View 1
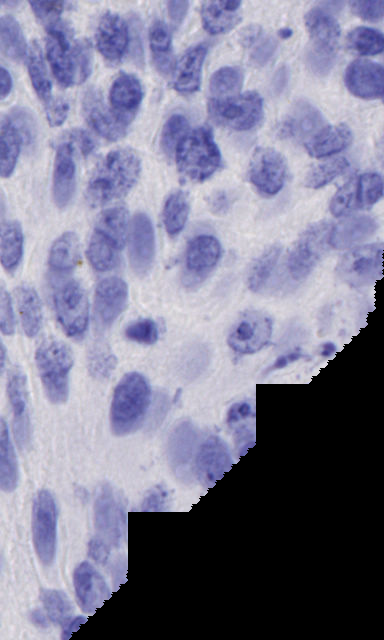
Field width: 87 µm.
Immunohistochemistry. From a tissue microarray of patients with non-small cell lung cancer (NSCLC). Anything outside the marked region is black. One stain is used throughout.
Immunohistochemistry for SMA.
The field consists mainly of tumor.
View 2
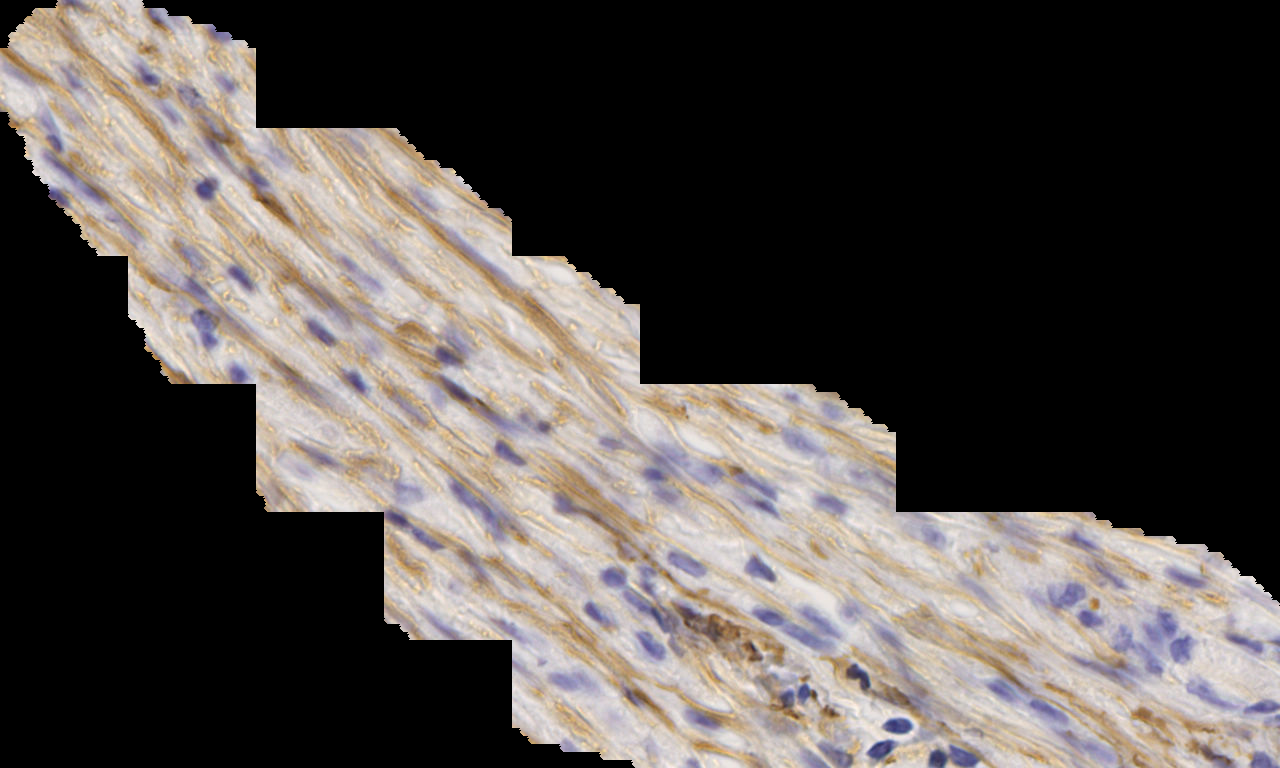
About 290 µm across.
Predominantly stromal tissue.